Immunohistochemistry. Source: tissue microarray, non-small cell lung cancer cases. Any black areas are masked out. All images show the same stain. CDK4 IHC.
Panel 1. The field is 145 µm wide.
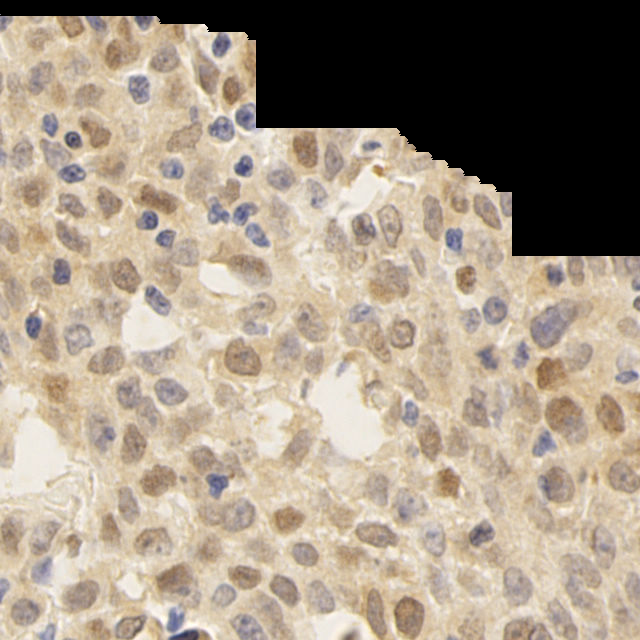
Tissue: tumor
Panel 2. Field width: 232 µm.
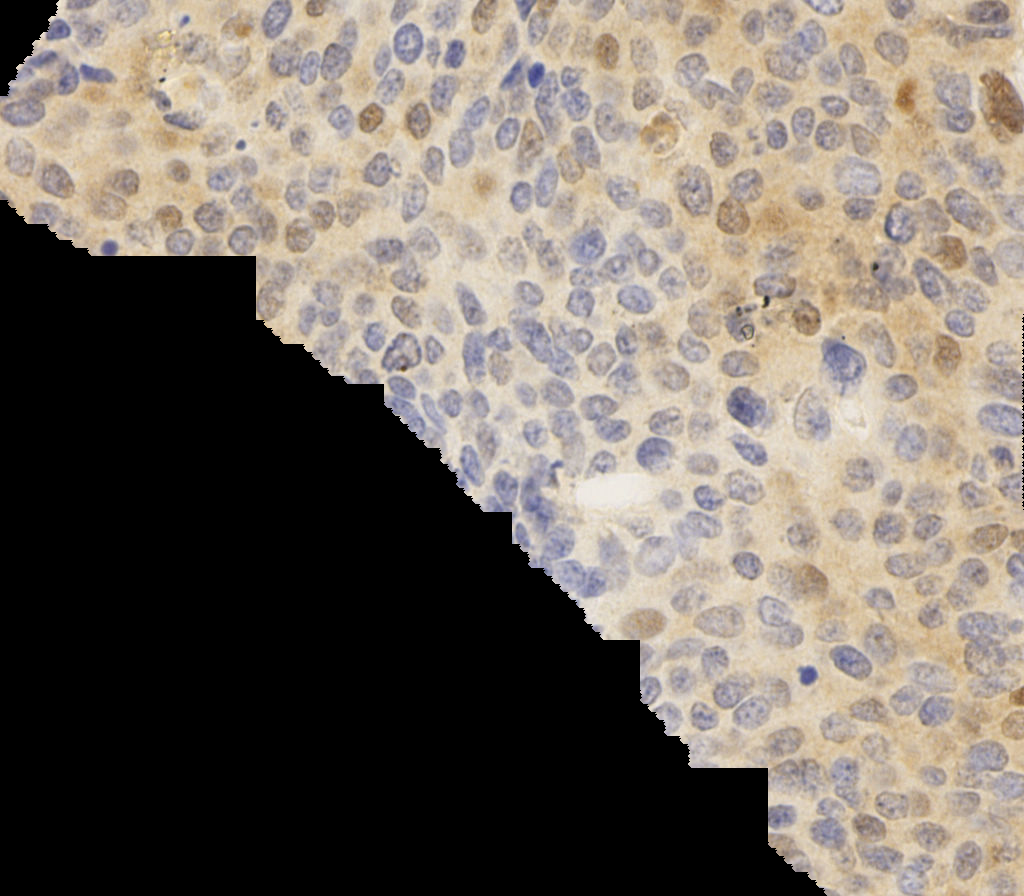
Tissue: tumor
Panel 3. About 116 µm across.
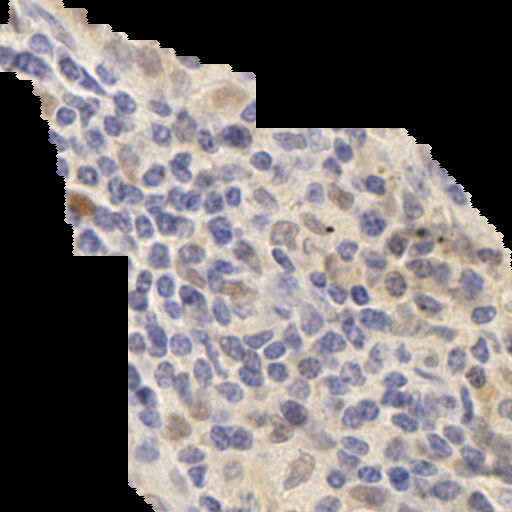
Tissue: immune cells